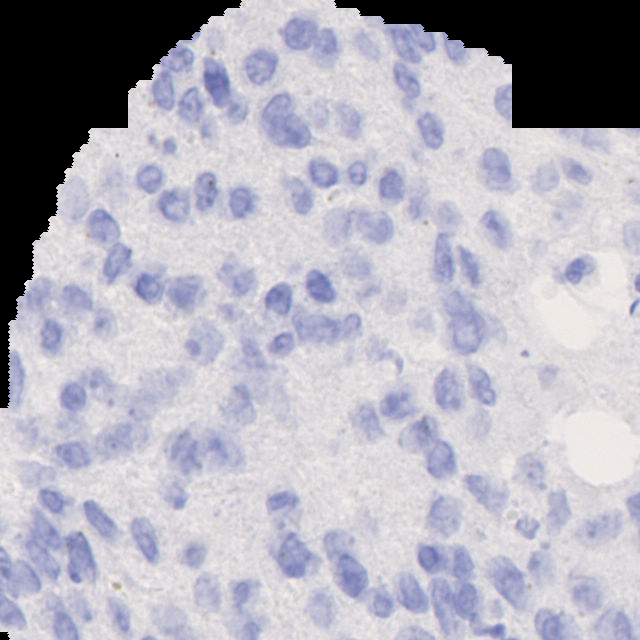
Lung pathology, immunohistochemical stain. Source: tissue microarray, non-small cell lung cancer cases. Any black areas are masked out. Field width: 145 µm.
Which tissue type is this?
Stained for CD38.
Tumor cells.